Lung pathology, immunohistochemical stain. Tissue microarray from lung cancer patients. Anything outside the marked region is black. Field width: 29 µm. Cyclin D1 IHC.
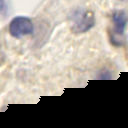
The field consists mainly of alveolar tissue.